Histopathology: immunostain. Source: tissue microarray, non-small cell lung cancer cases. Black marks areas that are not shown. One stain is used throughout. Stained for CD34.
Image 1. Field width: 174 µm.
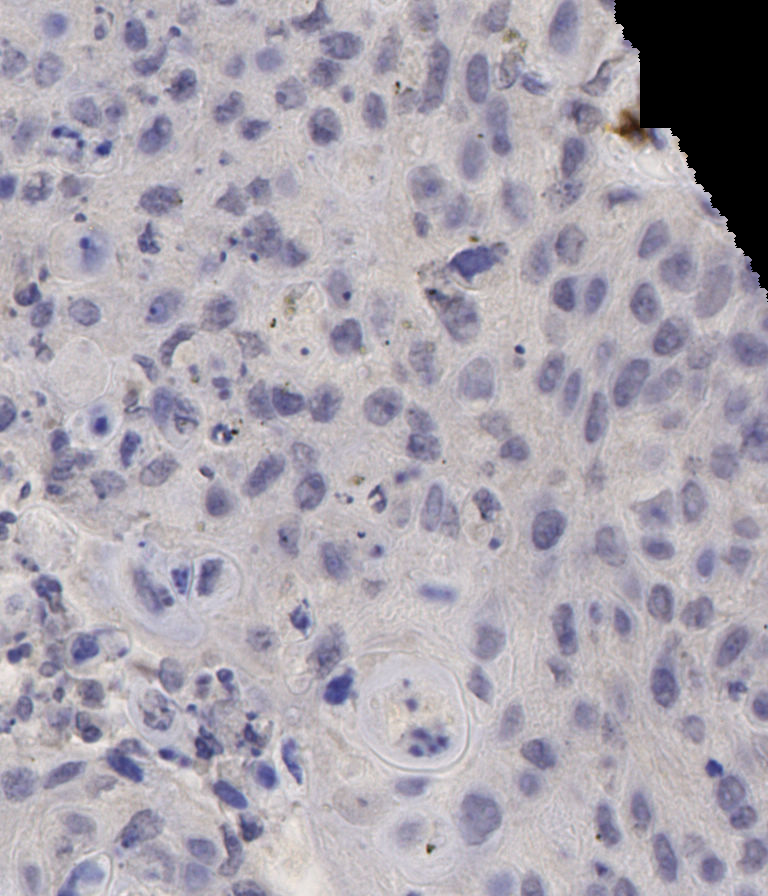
Tumor.
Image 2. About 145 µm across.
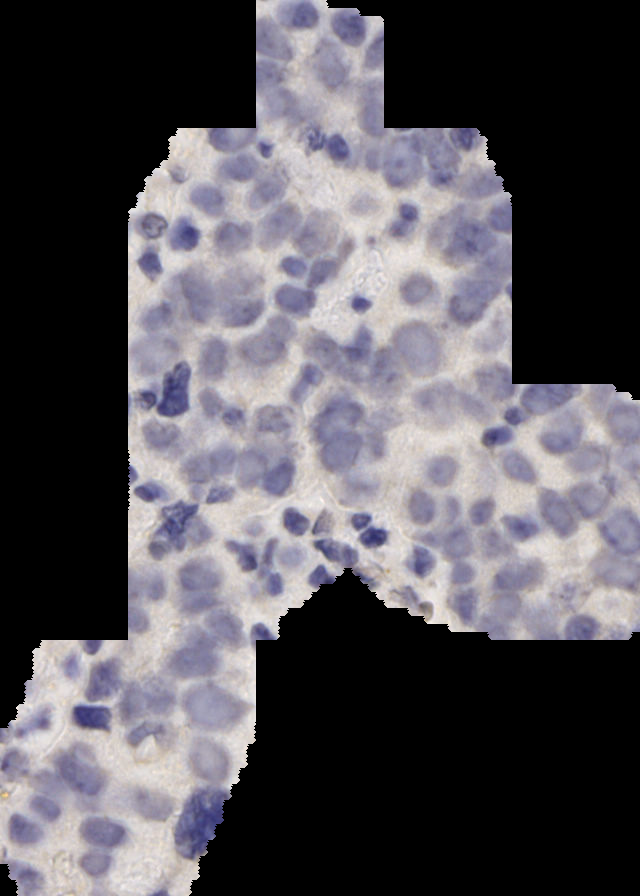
The region was marked as tumor.